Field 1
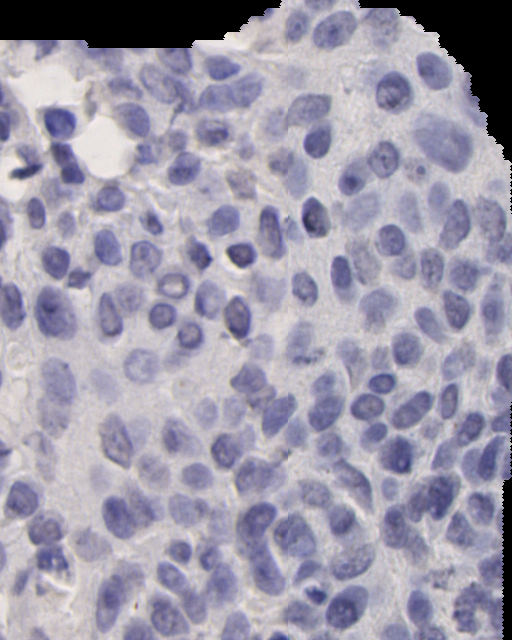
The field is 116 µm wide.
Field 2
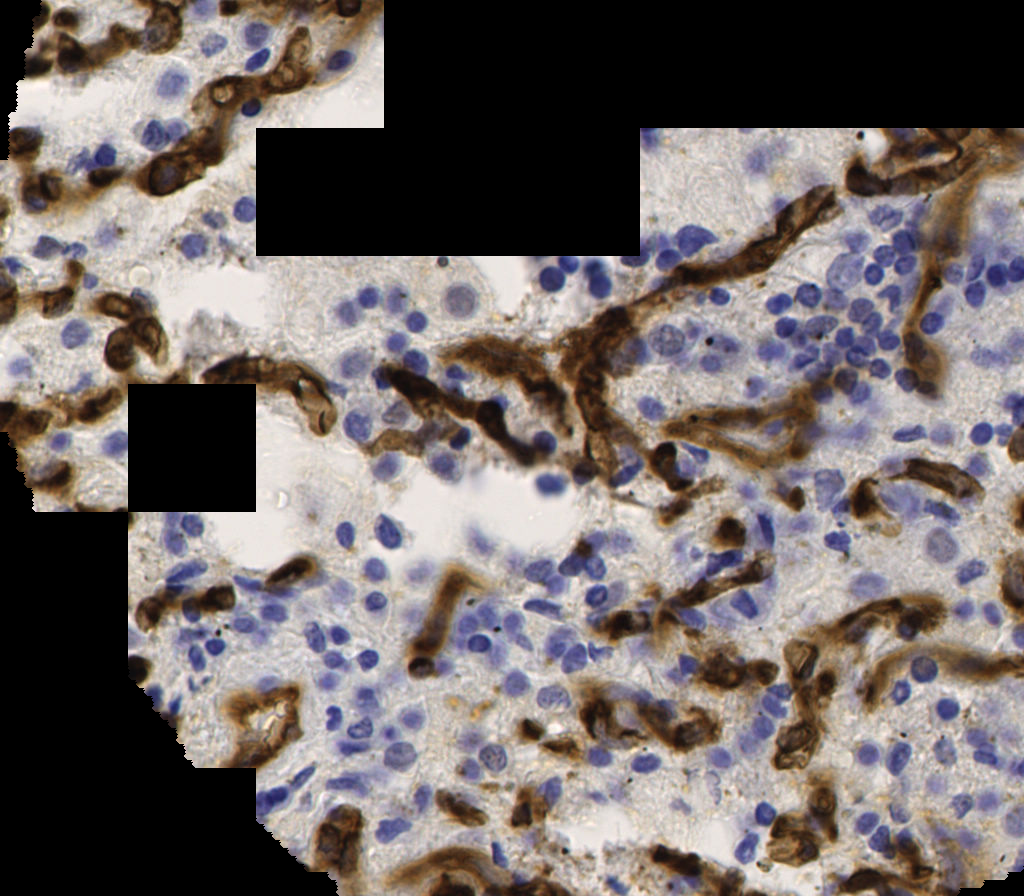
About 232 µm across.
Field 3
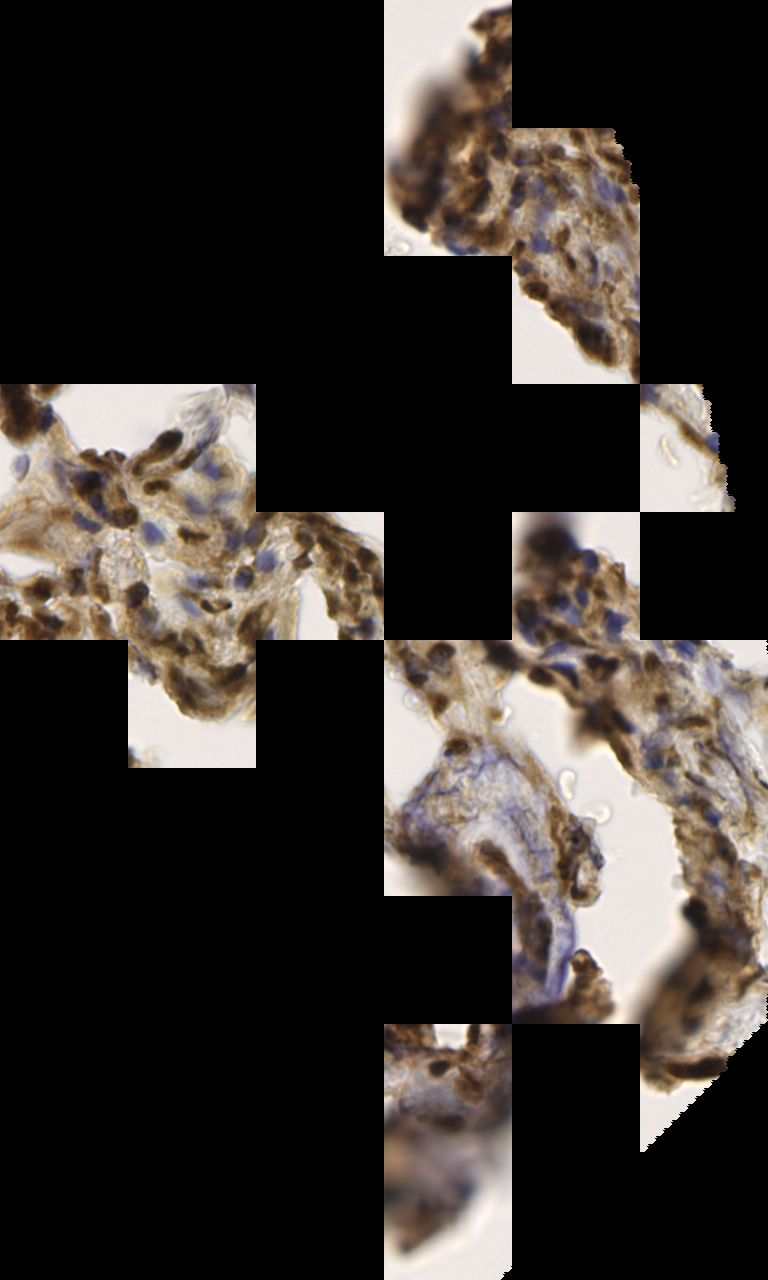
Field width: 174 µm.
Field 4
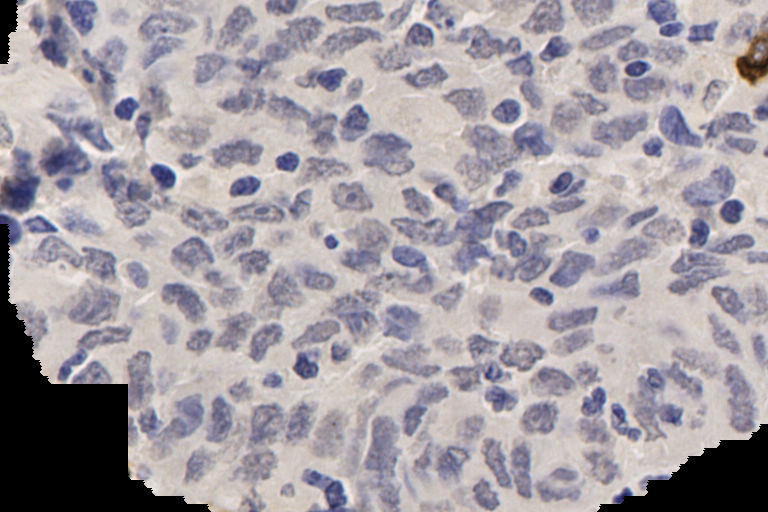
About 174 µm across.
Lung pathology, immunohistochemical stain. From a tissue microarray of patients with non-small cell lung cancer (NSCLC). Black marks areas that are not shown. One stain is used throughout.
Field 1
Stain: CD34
Tissue: tumor
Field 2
Tissue: alveoli
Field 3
Tissue: alveoli
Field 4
Tissue: tumor